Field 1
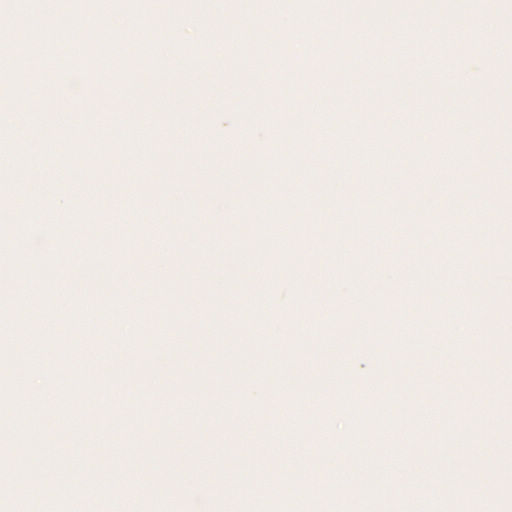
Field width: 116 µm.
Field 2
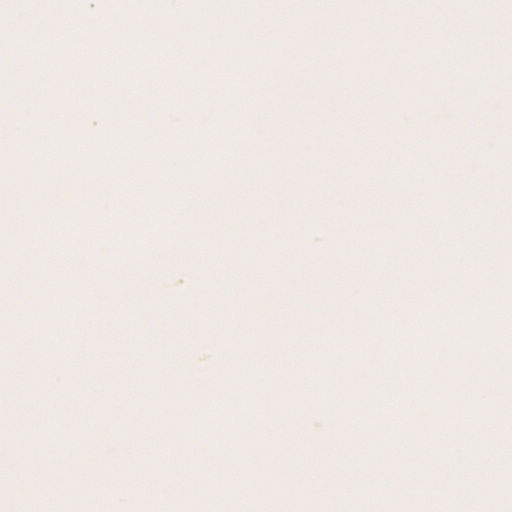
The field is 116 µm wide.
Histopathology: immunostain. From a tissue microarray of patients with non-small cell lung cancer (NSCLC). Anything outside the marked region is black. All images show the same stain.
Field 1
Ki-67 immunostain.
{"tissue": "background"}
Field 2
{"tissue": "background"}